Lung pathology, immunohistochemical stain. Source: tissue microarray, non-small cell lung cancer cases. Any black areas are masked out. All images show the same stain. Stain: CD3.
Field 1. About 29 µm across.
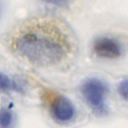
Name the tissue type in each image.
Alveolar tissue.
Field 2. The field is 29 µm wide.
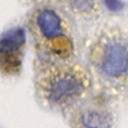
Alveolar tissue.